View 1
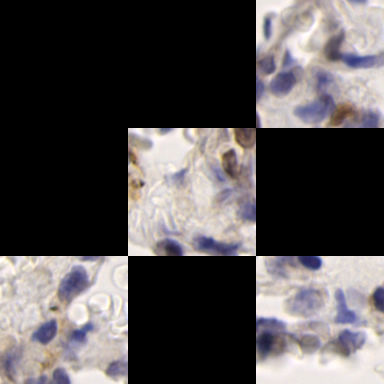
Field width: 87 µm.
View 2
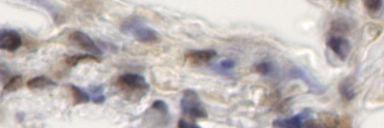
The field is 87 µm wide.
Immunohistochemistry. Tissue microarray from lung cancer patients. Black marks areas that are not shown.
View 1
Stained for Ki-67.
Alveoli.
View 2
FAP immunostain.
Predominantly alveoli.